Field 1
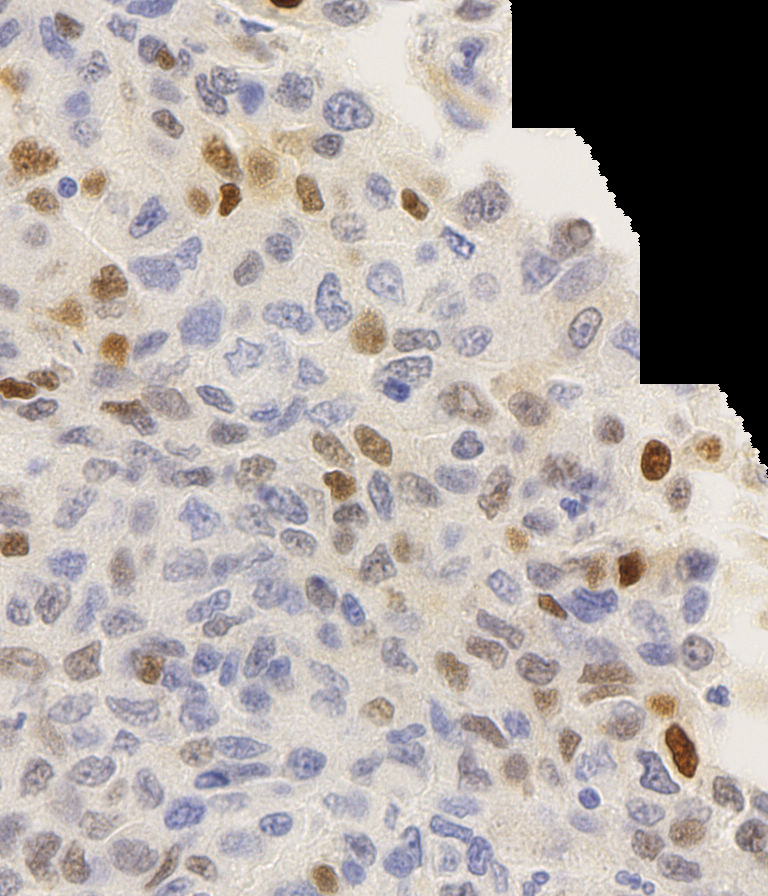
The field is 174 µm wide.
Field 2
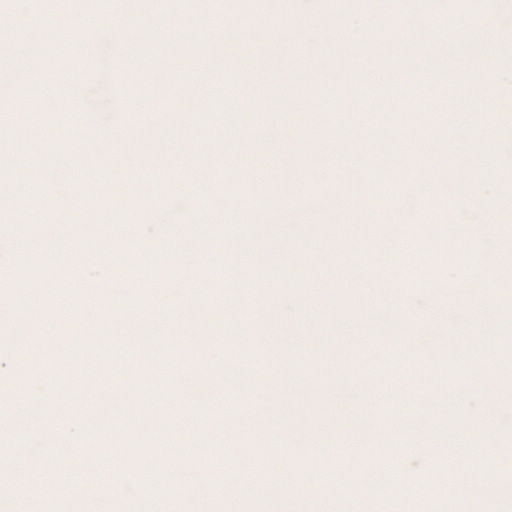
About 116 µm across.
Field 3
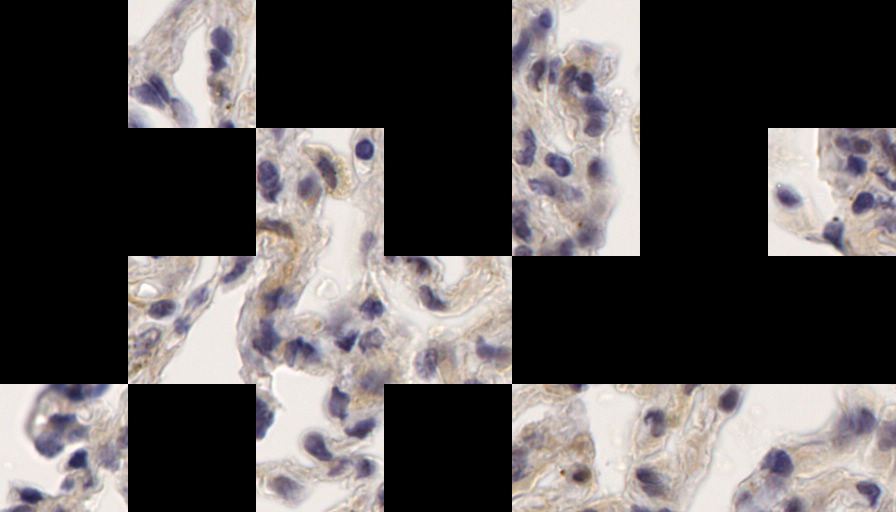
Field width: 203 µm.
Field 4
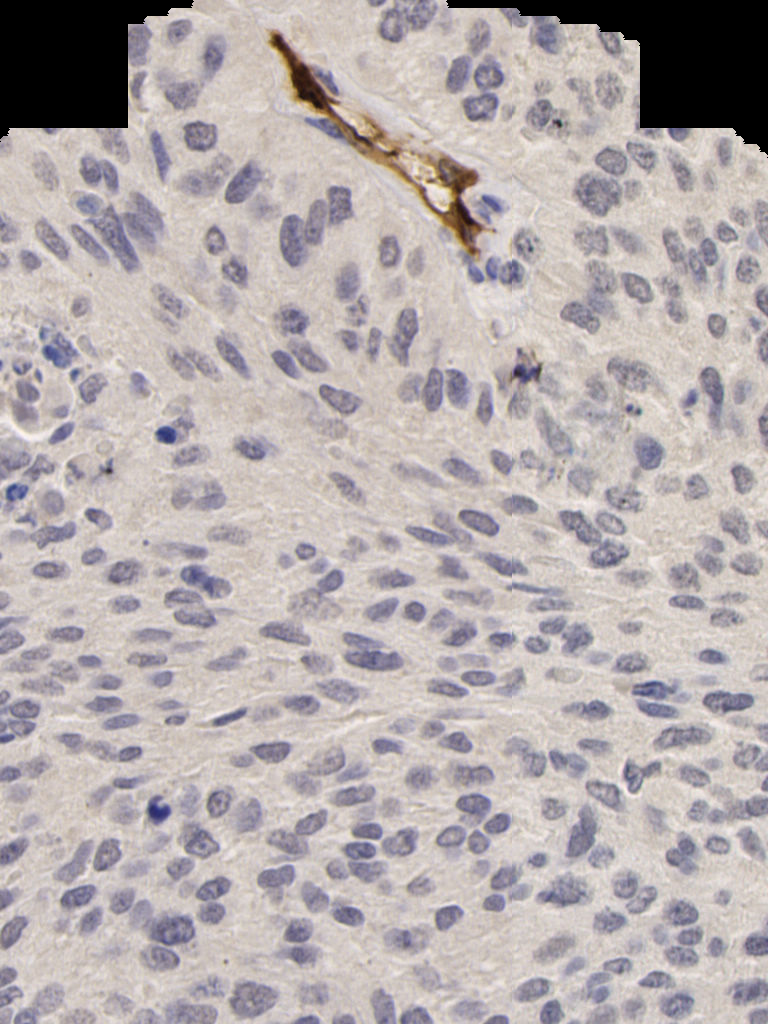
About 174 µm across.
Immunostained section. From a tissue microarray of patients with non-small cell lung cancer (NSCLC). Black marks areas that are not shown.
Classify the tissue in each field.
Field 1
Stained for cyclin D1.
Tumor cells.
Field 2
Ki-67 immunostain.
Background.
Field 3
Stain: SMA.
Alveoli.
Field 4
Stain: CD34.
Tumor cells.